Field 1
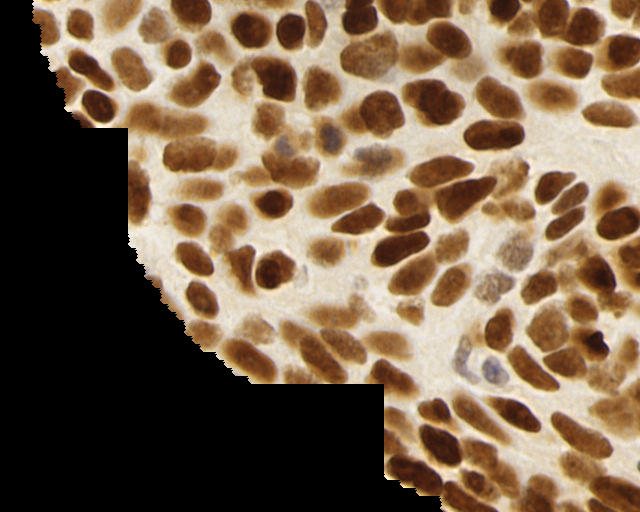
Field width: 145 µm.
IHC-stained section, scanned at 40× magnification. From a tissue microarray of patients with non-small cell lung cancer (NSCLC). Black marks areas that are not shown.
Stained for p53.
Tumor cells.
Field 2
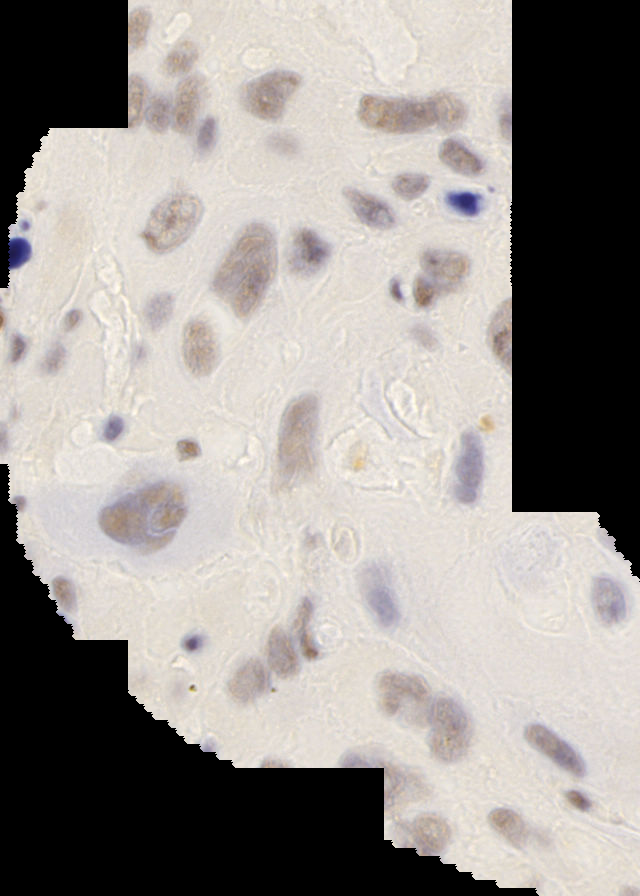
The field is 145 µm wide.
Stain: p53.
Tumor cells.
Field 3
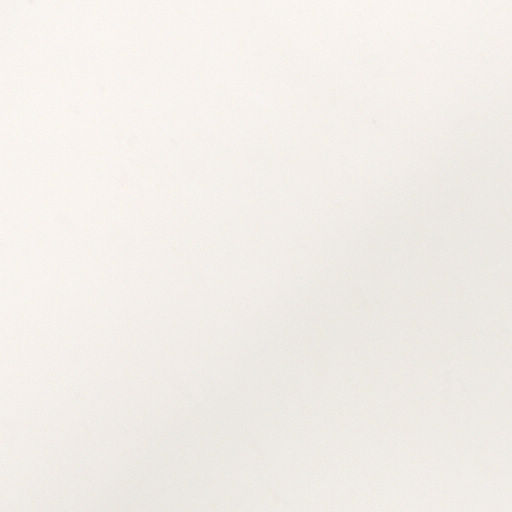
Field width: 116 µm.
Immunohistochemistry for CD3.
Background.
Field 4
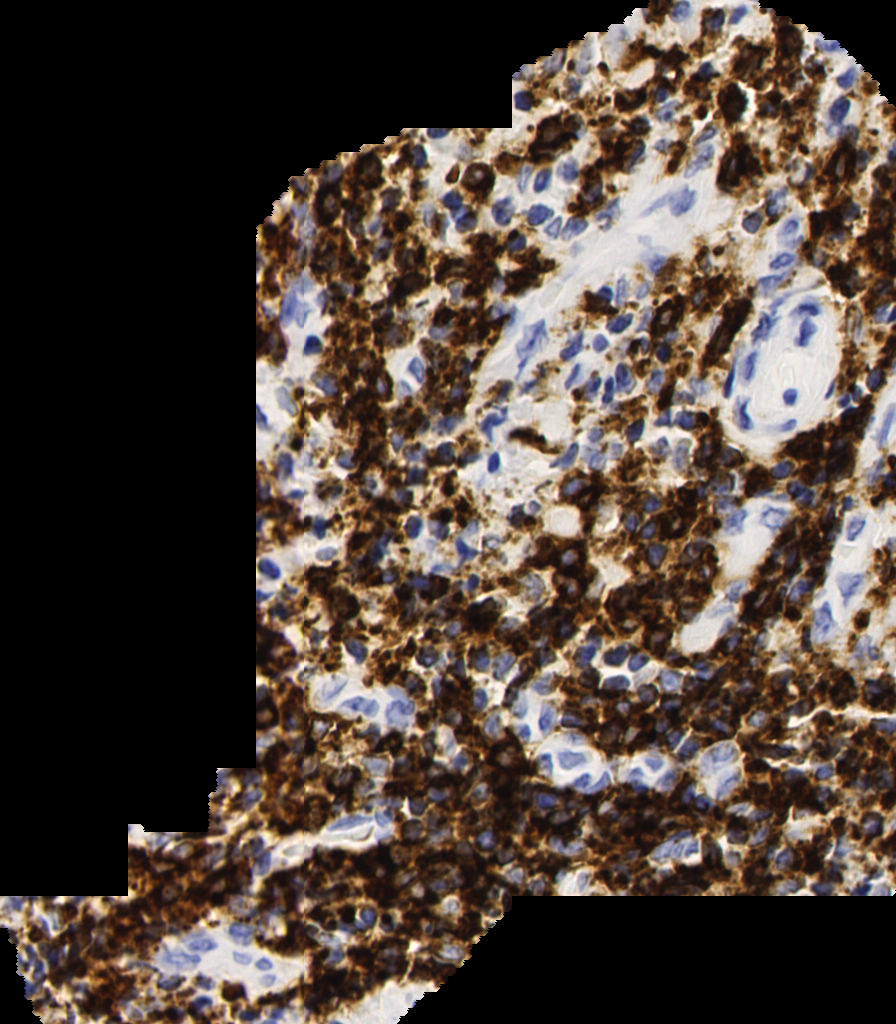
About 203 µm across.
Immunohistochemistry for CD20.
This field shows immune cells.